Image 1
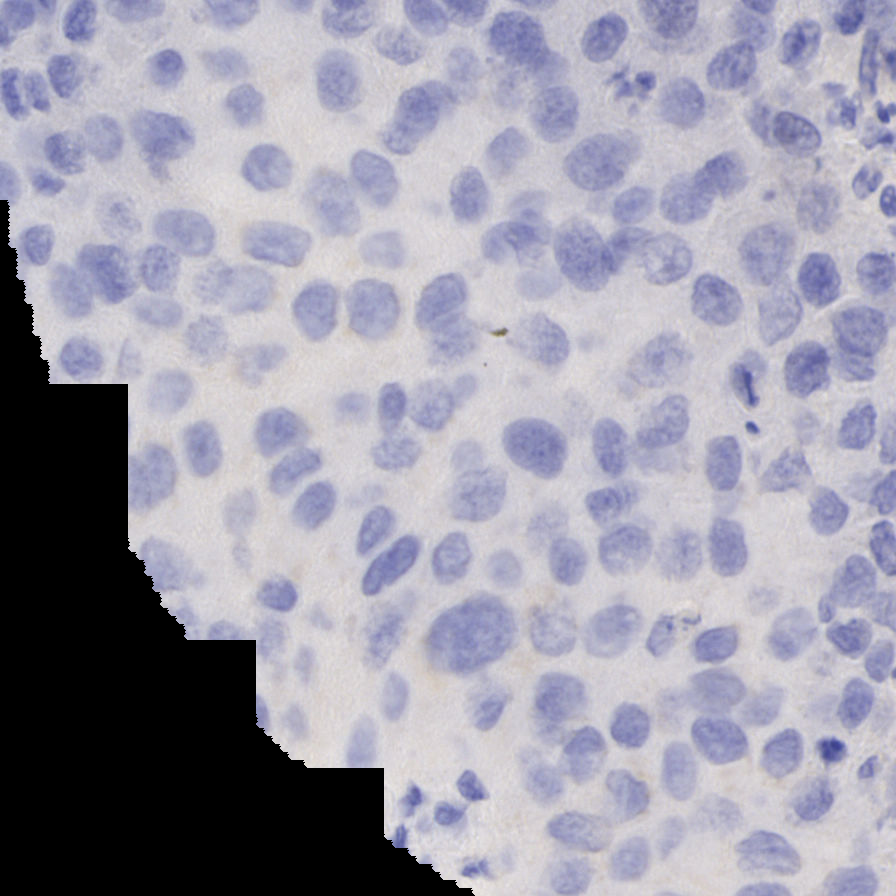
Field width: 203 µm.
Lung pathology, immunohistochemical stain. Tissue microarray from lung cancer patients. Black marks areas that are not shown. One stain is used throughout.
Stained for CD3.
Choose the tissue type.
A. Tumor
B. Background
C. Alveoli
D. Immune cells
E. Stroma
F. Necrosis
A. Tumor
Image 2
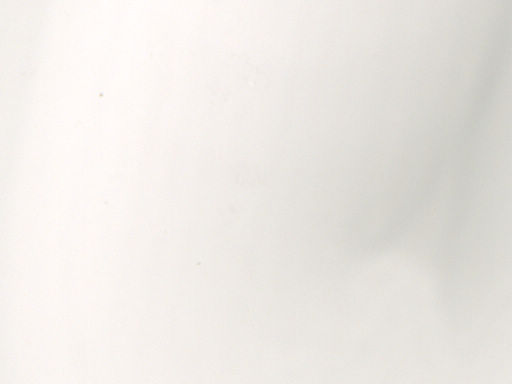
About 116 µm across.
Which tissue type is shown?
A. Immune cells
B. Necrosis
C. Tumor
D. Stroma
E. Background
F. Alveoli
E. Background